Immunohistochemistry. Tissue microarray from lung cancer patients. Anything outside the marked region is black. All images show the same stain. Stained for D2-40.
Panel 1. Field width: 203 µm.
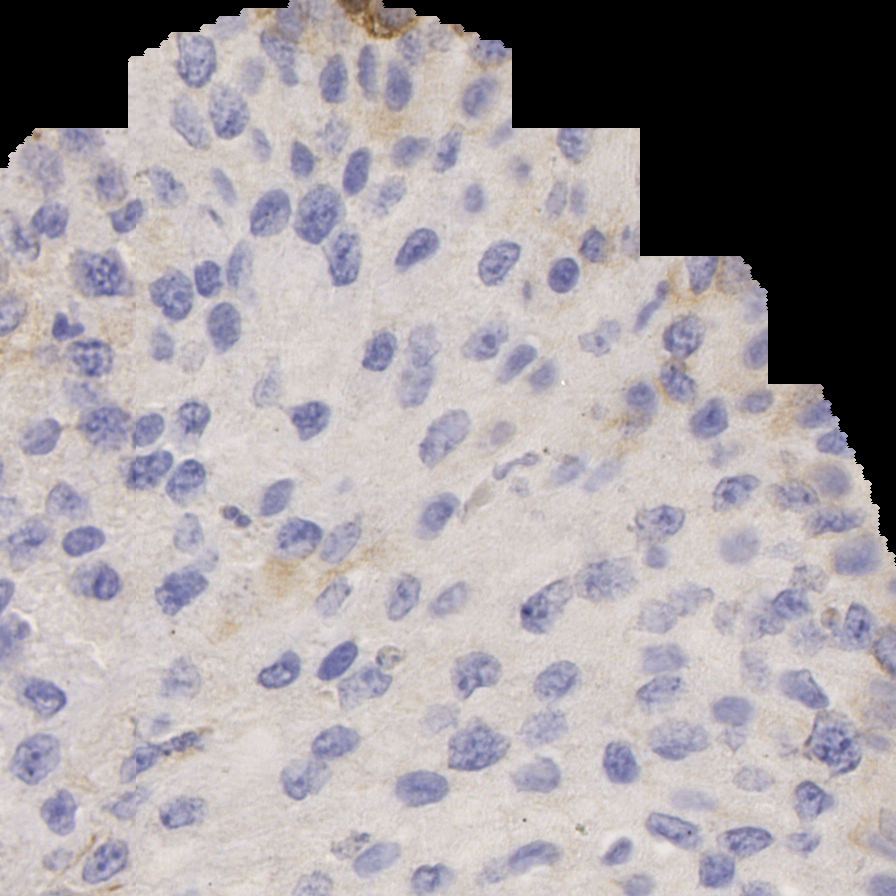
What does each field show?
Tumor.
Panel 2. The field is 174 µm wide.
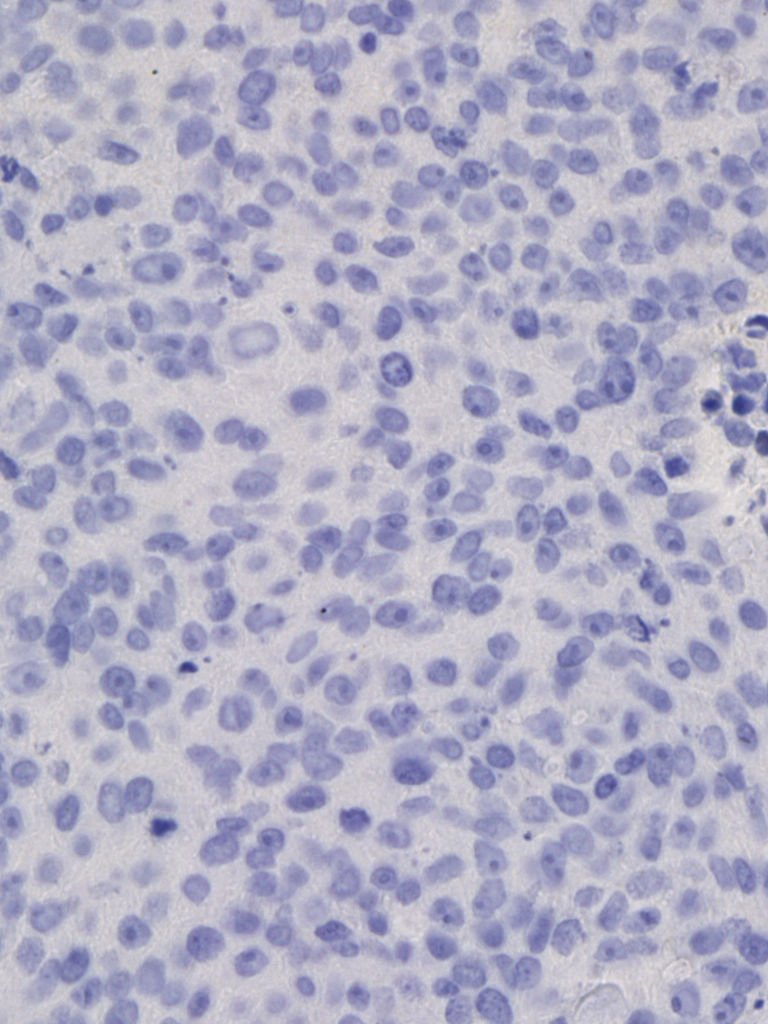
Tumor.
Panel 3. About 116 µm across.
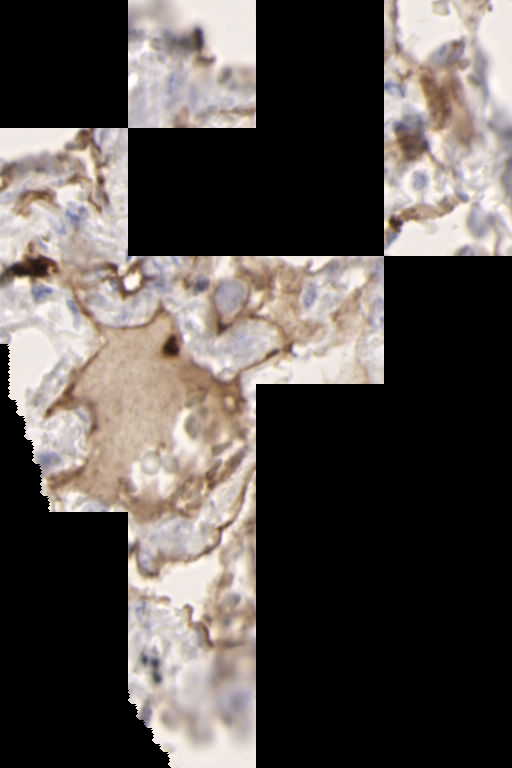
Alveoli.